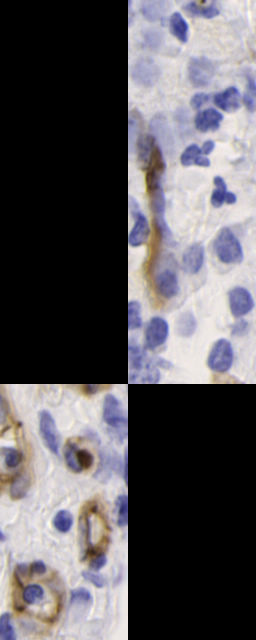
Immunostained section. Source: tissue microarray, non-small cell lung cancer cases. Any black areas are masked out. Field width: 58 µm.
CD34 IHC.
Tissue type: alveoli.